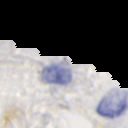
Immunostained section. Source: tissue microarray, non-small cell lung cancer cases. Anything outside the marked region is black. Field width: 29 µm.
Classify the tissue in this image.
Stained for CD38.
Alveolar tissue.